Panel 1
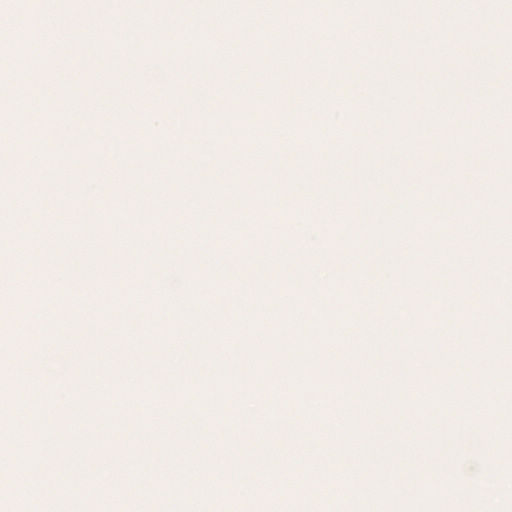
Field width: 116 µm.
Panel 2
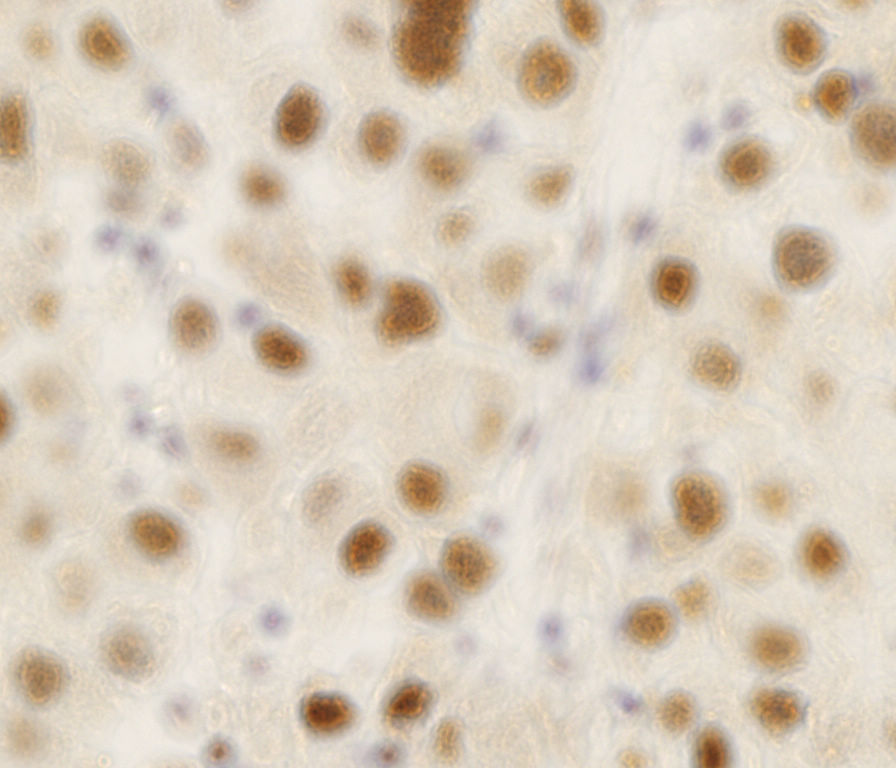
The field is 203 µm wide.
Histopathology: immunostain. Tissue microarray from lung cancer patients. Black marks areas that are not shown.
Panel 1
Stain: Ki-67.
{"tissue": "background"}
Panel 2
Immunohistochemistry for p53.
{"tissue": "tumor"}